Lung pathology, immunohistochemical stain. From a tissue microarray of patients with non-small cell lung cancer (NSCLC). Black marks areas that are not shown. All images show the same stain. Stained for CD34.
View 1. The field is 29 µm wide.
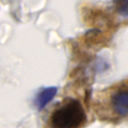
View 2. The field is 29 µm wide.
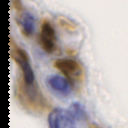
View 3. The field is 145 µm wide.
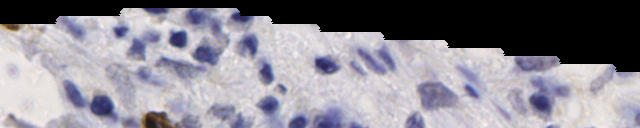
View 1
Tissue: alveoli
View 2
Tissue: alveoli
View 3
Tissue: stroma